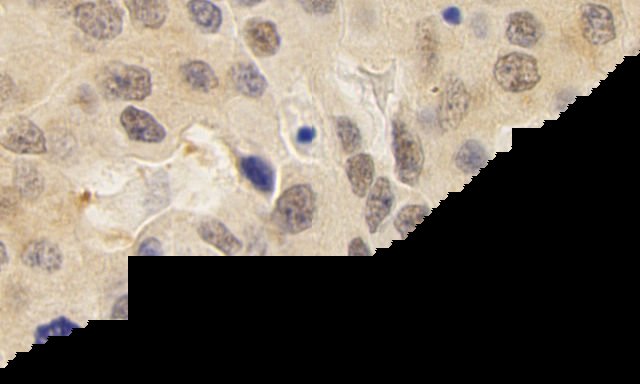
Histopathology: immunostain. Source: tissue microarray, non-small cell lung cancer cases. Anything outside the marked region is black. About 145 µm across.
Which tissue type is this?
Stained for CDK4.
Tumor tissue.